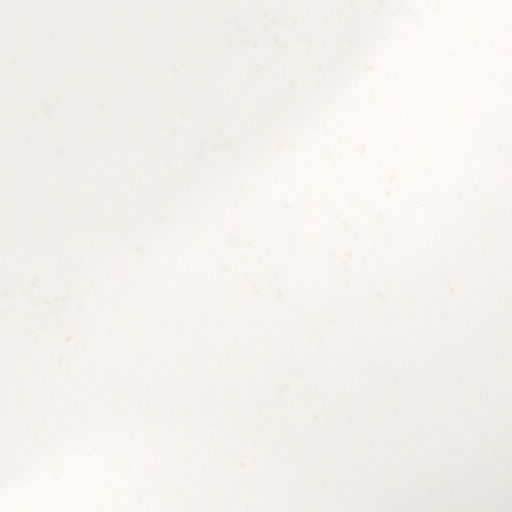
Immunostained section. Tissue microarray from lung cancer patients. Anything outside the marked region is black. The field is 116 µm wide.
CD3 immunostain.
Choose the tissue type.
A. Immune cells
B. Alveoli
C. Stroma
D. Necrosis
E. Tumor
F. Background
F. Background